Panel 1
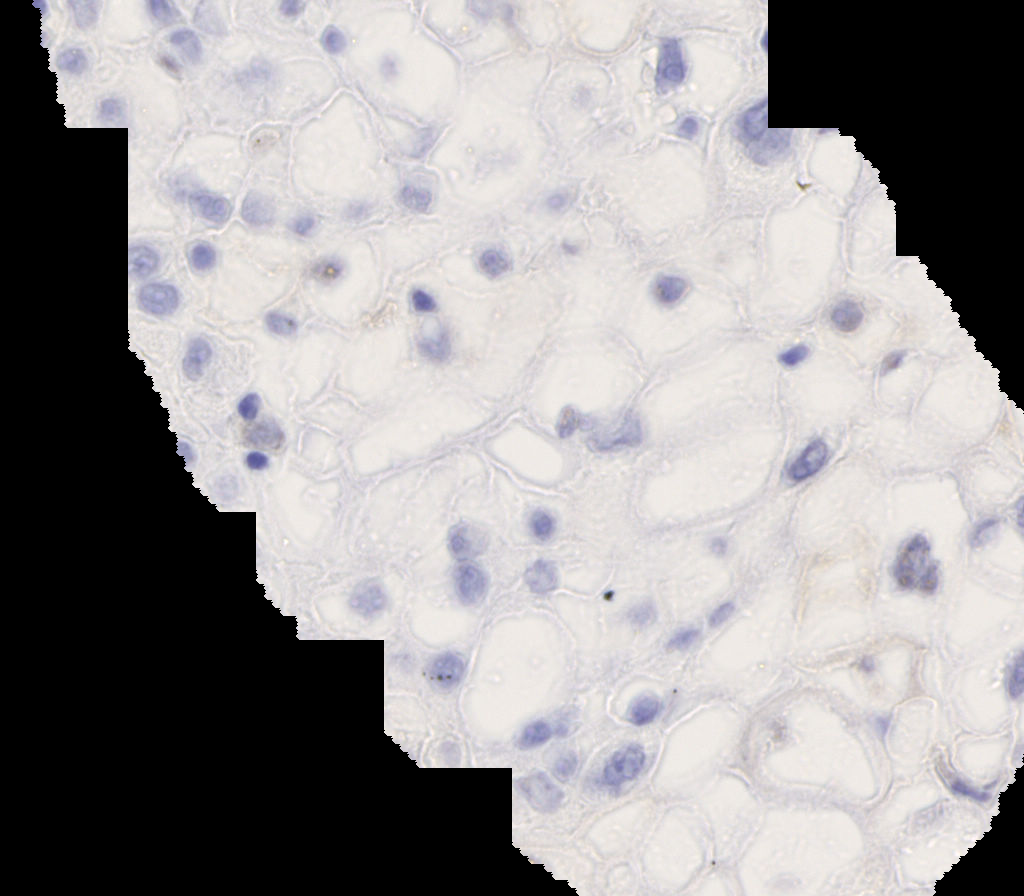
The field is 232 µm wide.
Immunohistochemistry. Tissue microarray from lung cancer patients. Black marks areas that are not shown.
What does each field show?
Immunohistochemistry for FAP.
Tumor tissue.
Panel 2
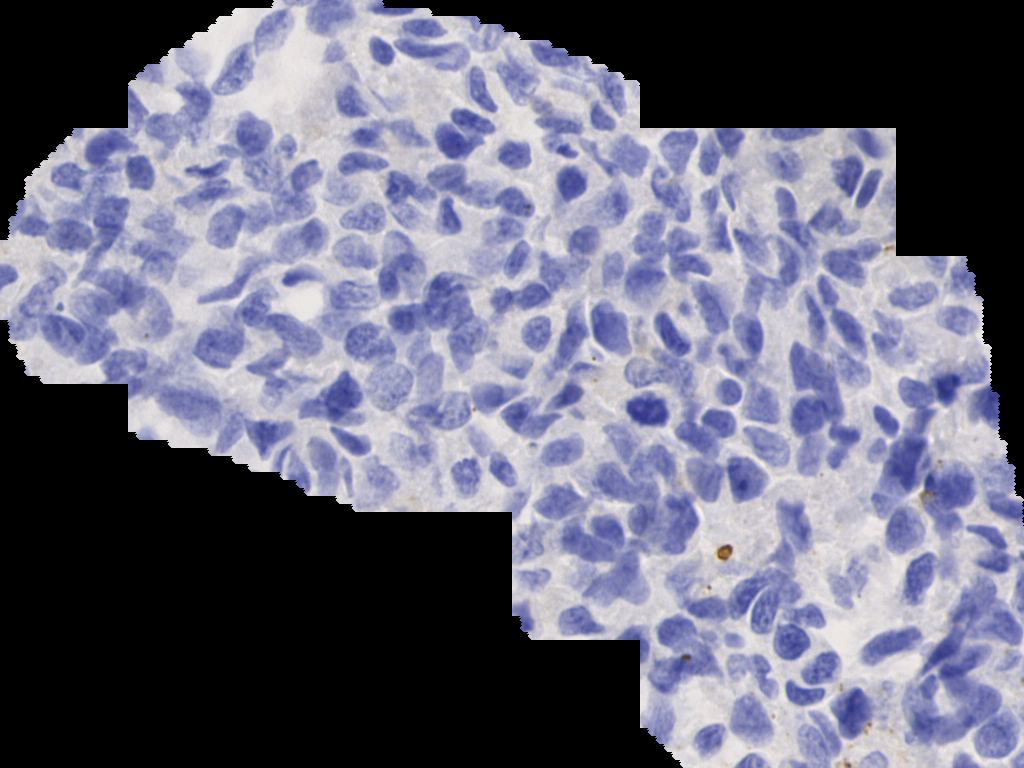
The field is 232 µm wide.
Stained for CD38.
Tumor tissue.